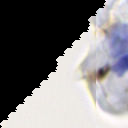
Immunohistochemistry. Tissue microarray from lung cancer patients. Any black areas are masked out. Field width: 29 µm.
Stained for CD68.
{"tissue": "alveoli"}